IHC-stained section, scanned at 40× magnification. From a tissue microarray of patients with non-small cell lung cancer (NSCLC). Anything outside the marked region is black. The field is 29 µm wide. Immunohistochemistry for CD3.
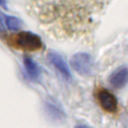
The region was marked as alveoli.